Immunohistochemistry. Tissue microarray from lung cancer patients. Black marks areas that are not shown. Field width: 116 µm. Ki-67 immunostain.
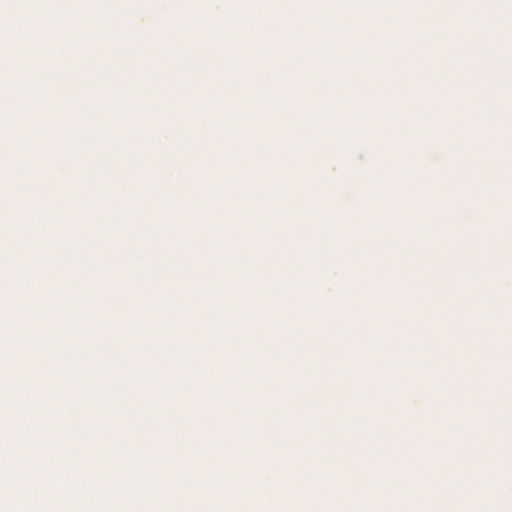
Labeled "background".